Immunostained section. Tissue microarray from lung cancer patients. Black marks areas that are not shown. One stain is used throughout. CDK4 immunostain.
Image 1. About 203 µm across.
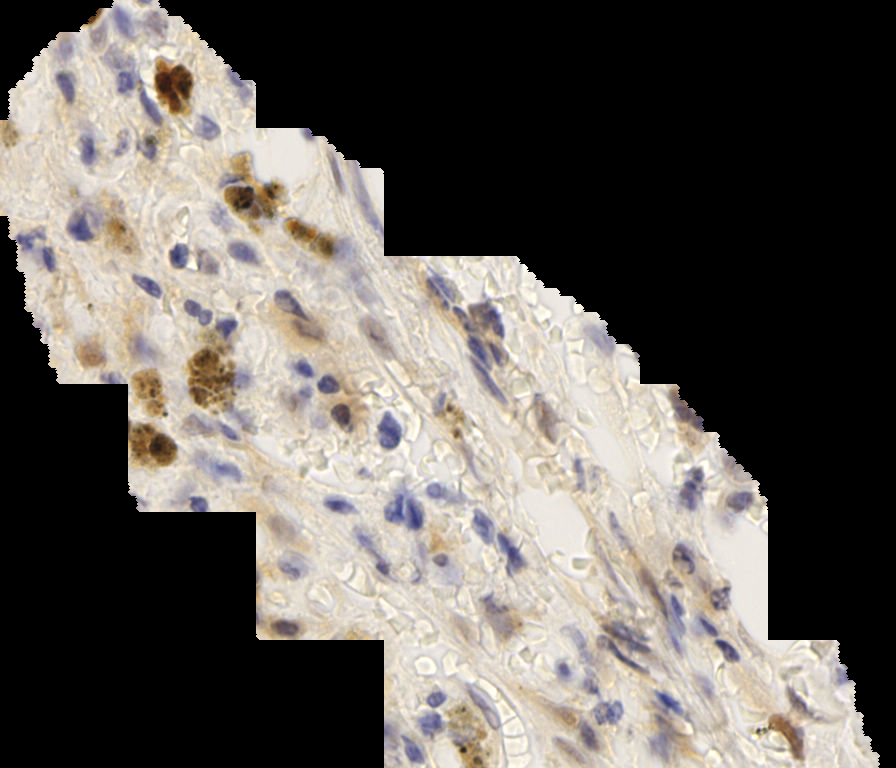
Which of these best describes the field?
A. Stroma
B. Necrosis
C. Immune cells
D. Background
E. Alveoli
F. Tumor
A. Stroma
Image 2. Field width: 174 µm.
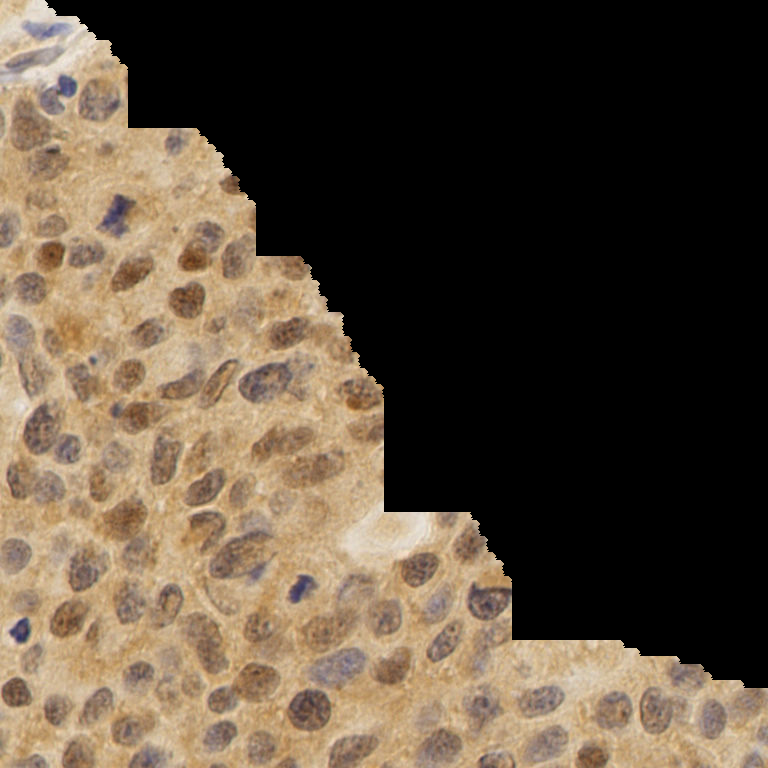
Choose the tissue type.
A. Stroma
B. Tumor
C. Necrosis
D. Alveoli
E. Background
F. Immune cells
B. Tumor